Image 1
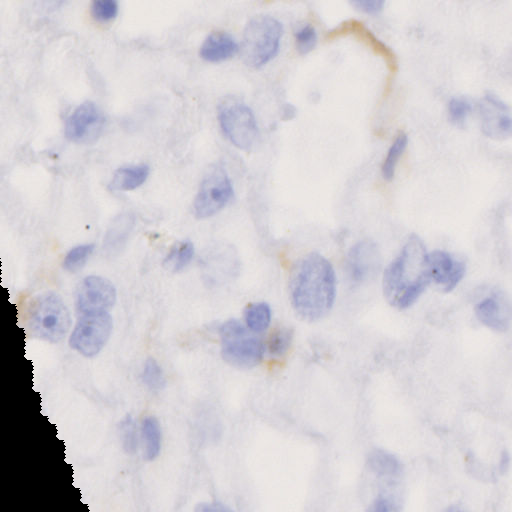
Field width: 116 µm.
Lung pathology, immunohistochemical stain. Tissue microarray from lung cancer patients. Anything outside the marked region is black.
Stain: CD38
Tissue: tumor
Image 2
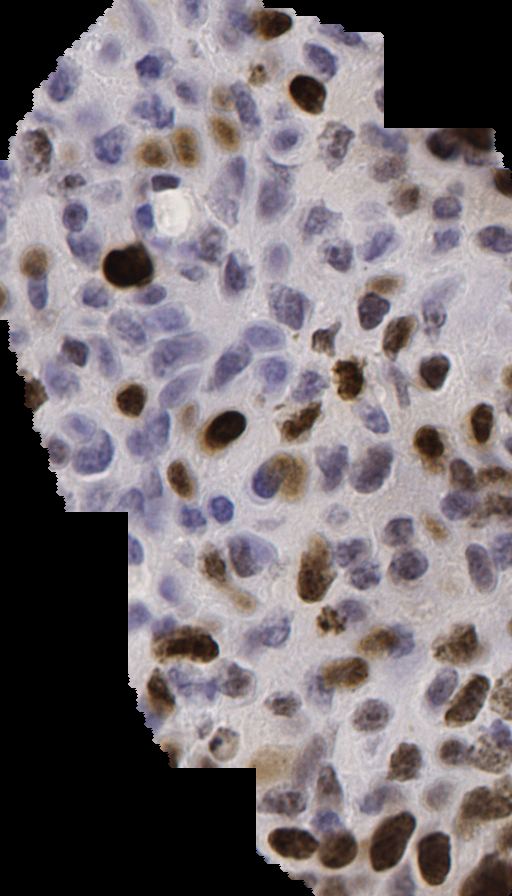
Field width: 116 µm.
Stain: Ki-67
Tissue: tumor
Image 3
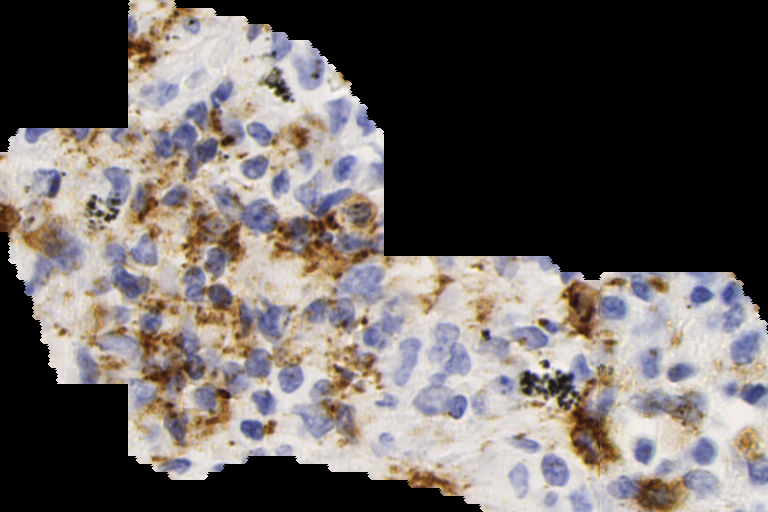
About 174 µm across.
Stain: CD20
Tissue: immune cells